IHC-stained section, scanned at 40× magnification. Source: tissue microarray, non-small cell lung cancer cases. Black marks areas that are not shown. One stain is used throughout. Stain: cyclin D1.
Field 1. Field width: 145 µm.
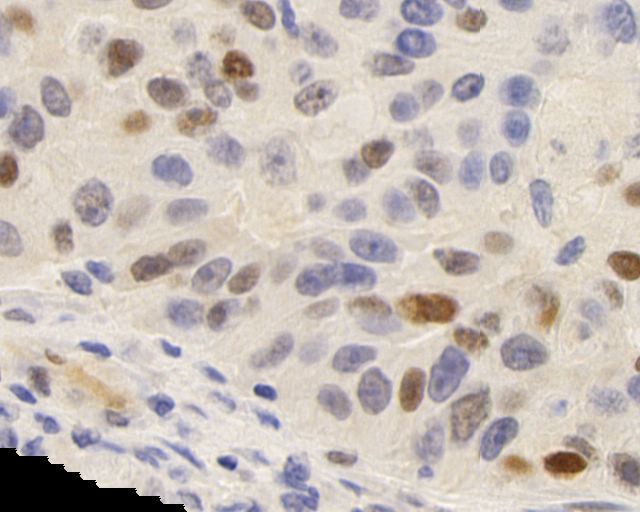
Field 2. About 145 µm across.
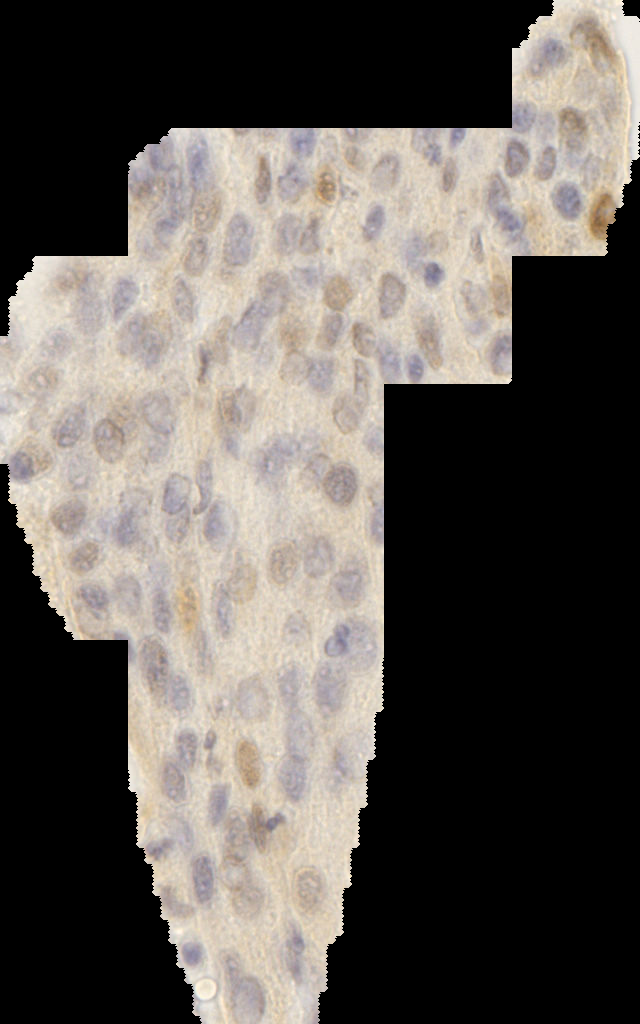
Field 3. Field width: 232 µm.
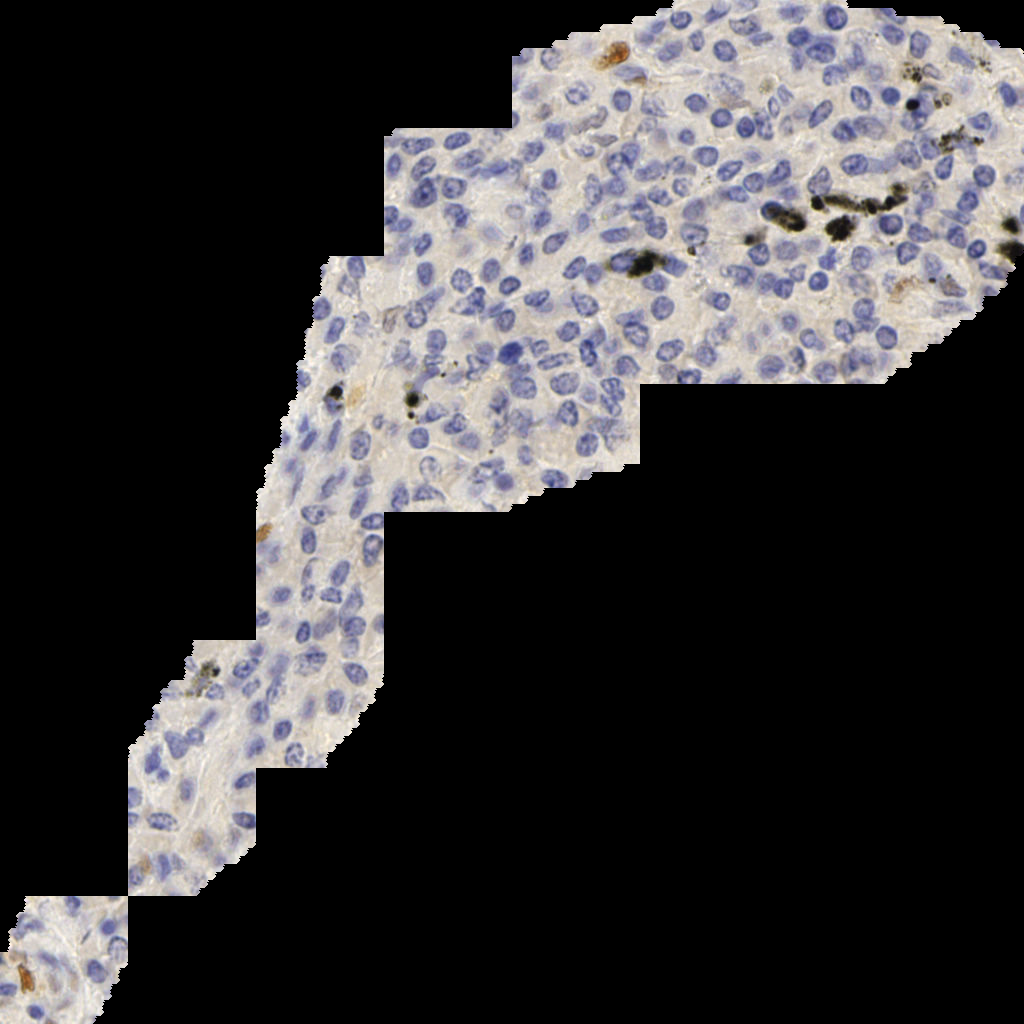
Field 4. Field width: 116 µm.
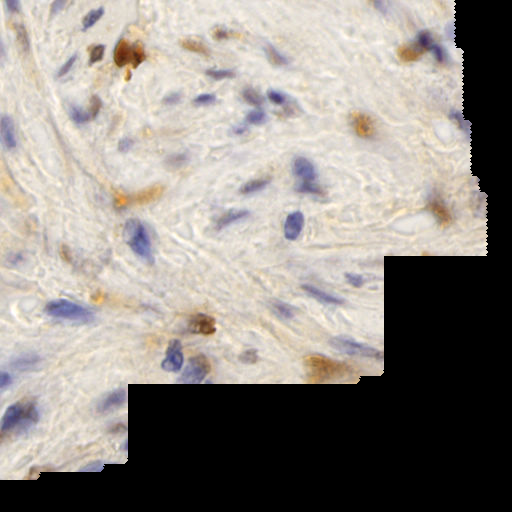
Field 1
Tumor tissue.
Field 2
This field shows tumor tissue.
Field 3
This field shows immune cells.
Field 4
Predominantly stromal tissue.